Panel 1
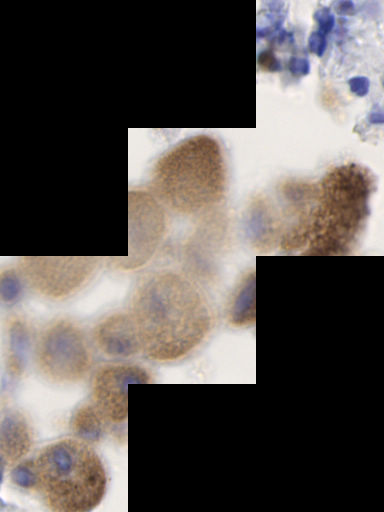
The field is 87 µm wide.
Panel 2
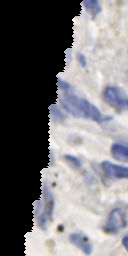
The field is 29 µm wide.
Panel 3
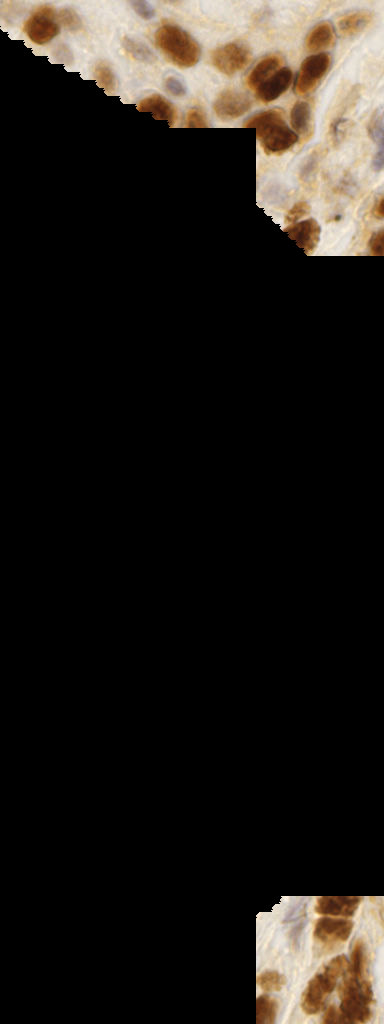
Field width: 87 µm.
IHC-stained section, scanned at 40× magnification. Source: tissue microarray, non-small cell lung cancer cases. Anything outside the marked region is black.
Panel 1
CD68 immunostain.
Alveoli.
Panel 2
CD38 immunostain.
Alveoli.
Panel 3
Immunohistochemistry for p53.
Tumor tissue.